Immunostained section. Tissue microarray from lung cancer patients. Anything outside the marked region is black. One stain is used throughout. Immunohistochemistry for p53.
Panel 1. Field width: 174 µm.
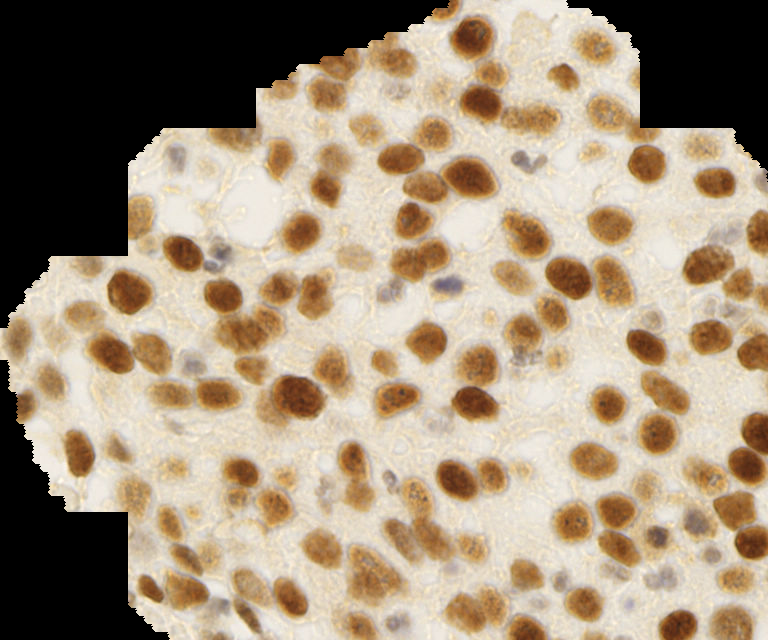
The field consists mainly of tumor.
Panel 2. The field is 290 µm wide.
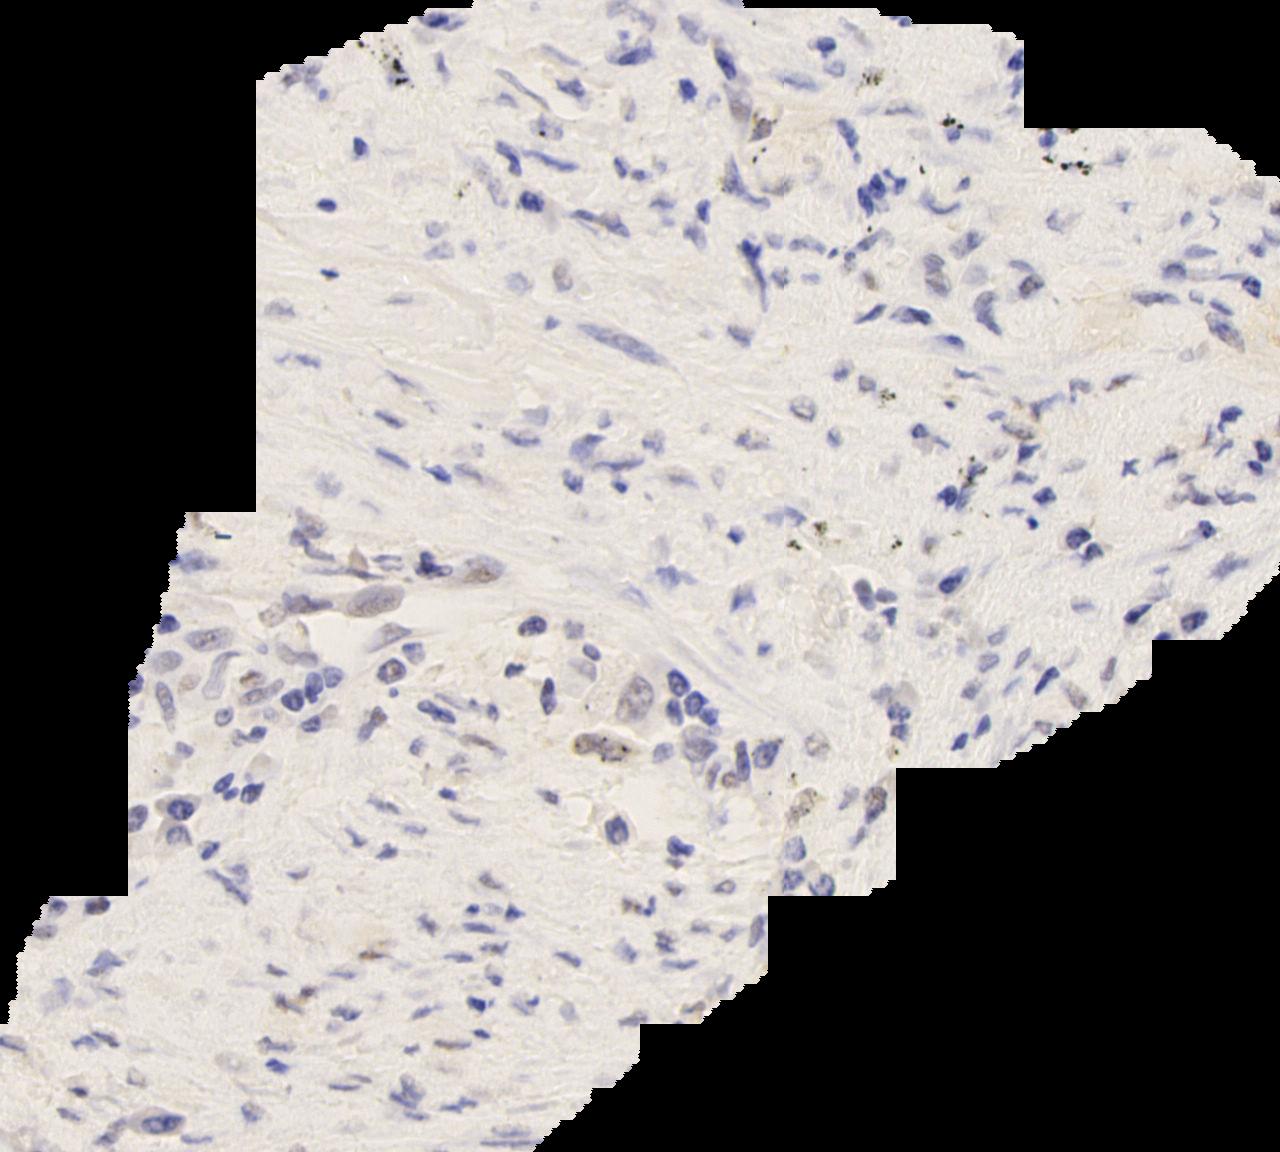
Tissue type: stroma.